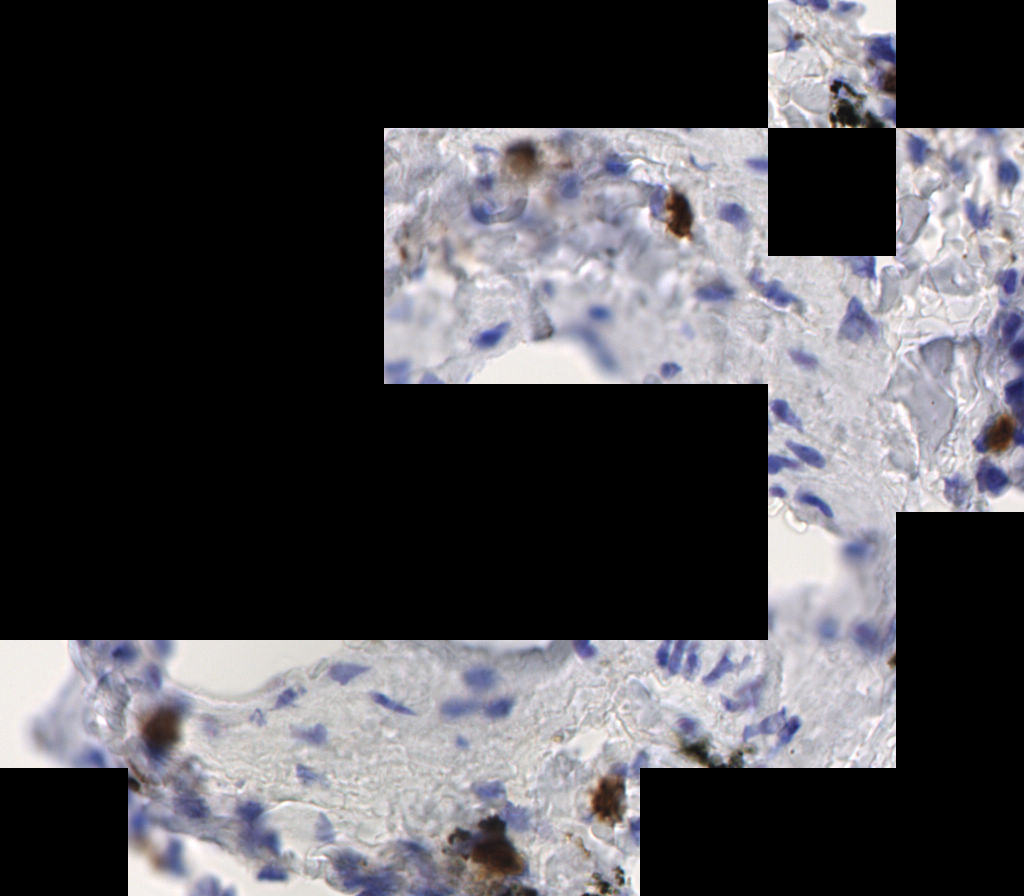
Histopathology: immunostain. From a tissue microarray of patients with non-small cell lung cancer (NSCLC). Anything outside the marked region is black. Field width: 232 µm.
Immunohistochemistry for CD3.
The field consists mainly of alveolar tissue.